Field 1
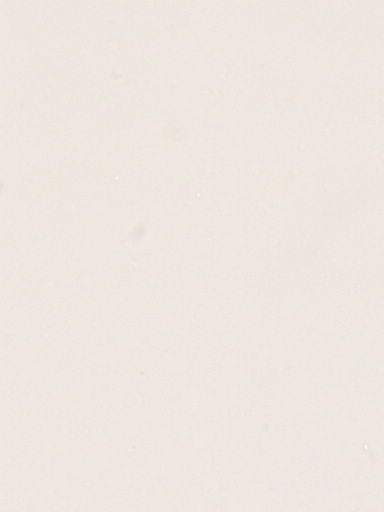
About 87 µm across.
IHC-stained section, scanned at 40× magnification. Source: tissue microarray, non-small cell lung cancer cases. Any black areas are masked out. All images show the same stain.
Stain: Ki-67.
Tissue type: background.
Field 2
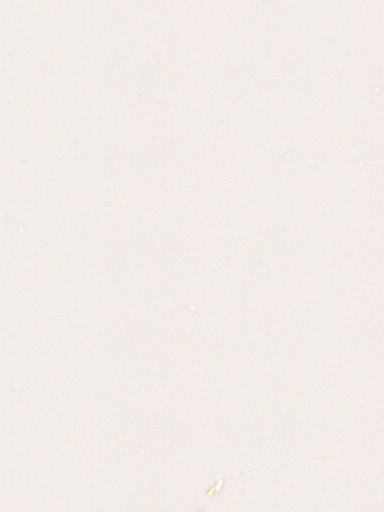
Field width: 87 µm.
Labeled "background".